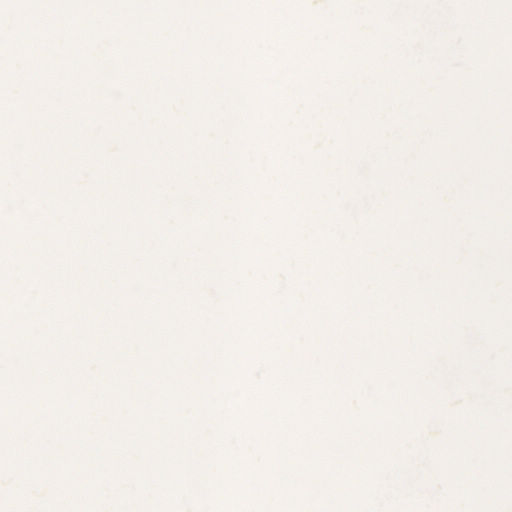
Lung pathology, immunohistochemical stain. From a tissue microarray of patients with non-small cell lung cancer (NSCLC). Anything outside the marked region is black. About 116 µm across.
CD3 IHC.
Background.